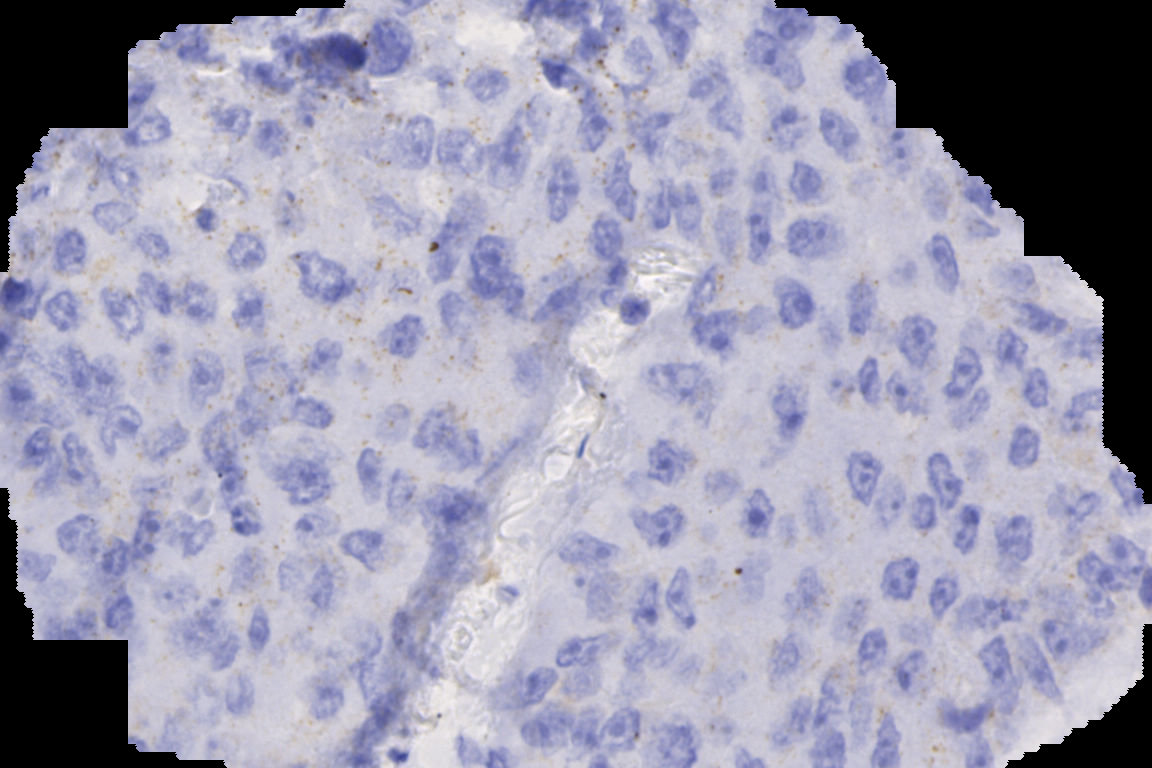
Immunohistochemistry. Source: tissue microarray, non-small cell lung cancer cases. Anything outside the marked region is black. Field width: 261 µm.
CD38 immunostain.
{"tissue": "tumor"}